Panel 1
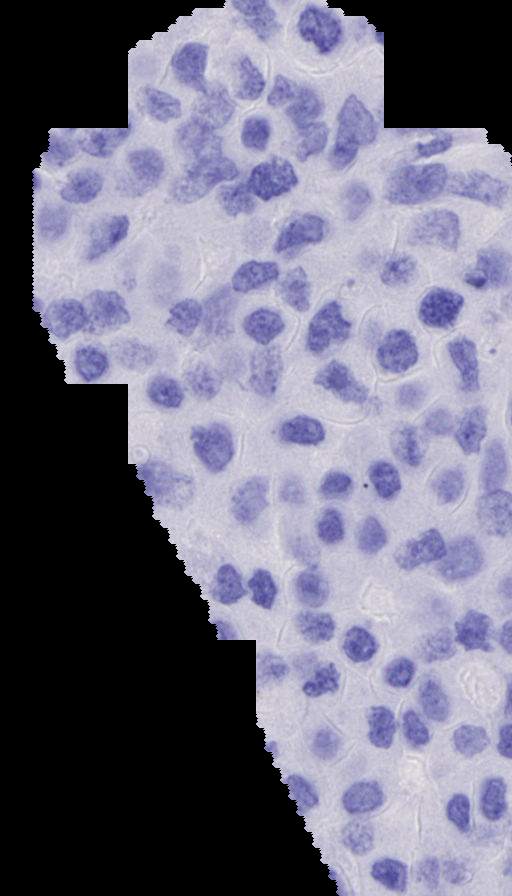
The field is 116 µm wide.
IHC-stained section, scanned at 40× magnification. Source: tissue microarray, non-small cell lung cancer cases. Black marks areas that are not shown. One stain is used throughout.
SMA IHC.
Predominantly tumor tissue.
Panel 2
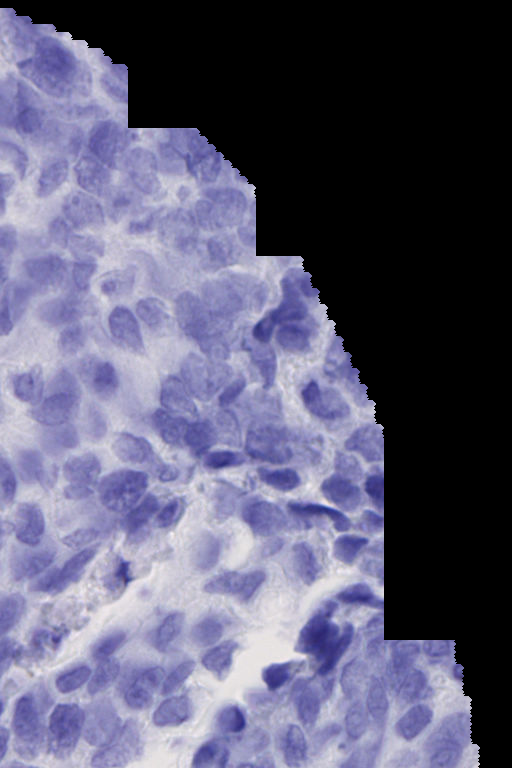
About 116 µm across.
The field consists mainly of tumor tissue.